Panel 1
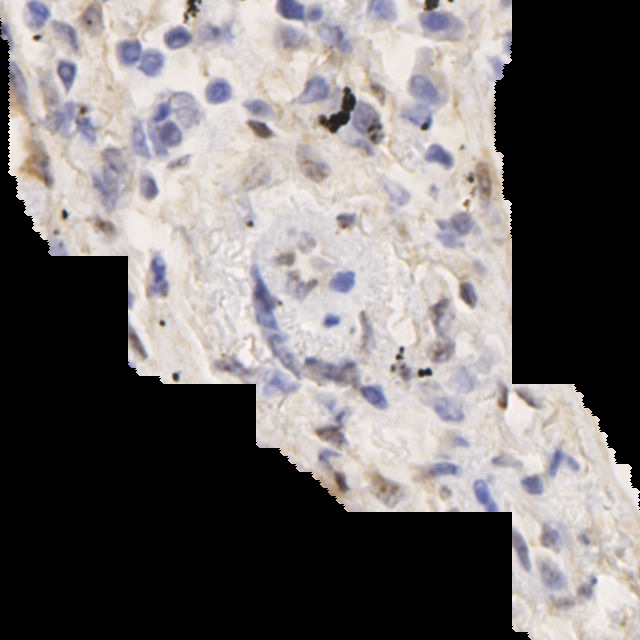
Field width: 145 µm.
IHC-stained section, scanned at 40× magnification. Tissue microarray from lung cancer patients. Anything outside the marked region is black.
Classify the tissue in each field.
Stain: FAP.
Stromal tissue.
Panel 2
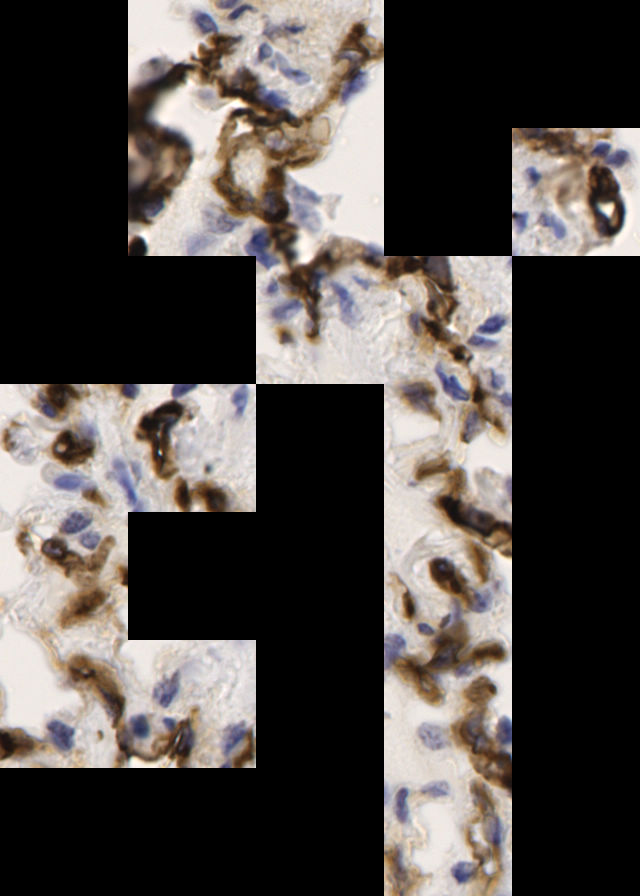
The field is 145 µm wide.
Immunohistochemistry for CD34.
Alveolar tissue.
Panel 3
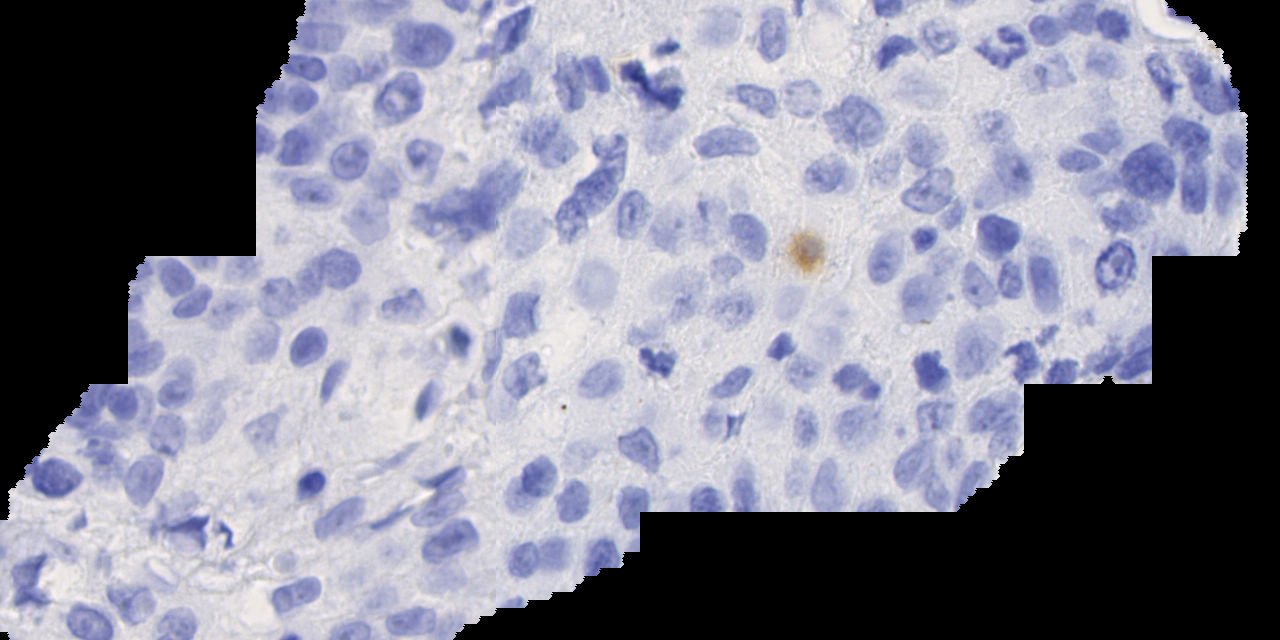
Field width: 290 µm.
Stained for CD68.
Tumor tissue.